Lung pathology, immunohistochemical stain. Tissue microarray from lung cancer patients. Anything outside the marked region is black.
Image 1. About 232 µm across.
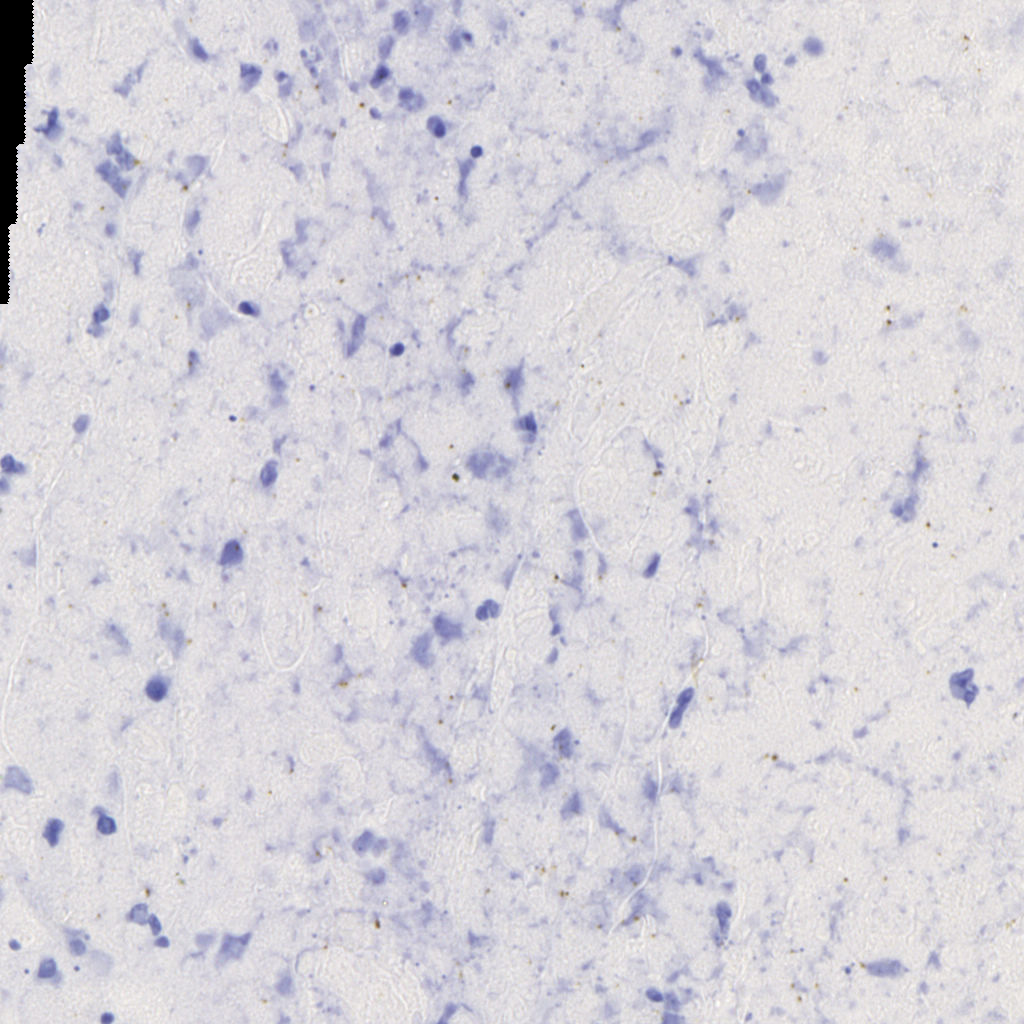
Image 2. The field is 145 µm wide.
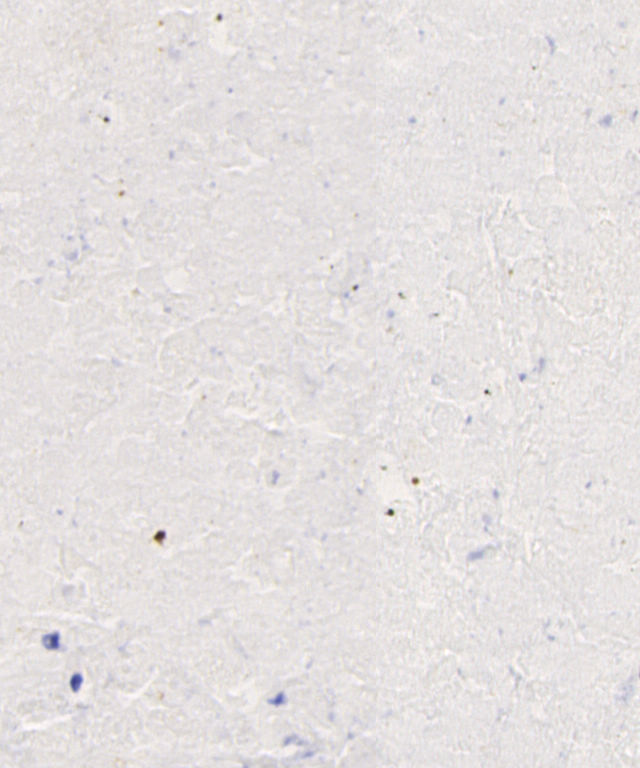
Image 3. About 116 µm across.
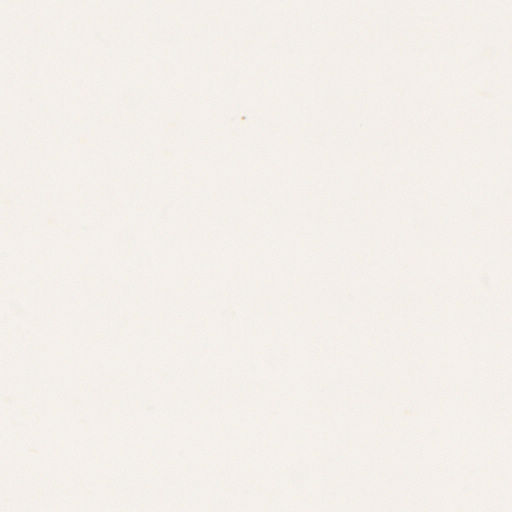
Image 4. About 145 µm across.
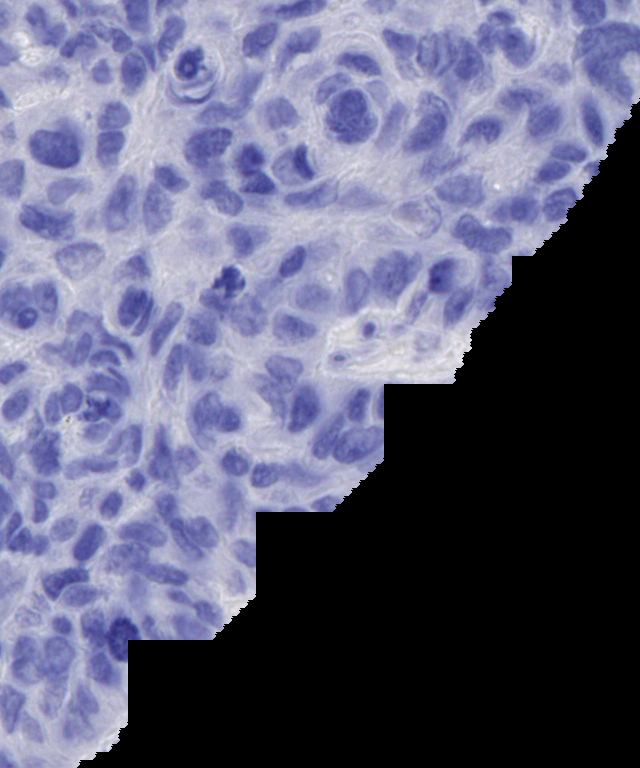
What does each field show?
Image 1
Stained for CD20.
Necrotic tissue.
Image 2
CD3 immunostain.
Necrotic tissue.
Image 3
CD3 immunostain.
Background.
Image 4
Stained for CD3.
Tumor.